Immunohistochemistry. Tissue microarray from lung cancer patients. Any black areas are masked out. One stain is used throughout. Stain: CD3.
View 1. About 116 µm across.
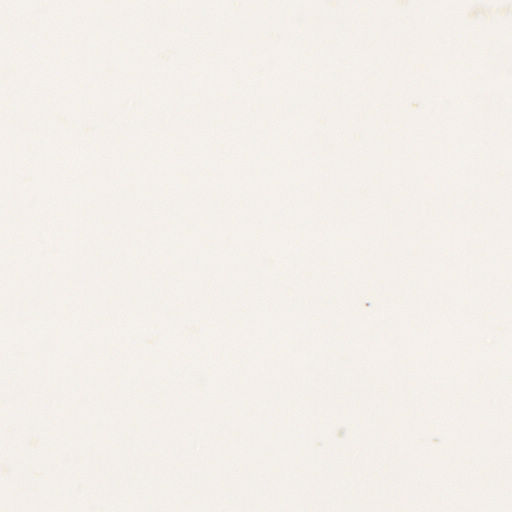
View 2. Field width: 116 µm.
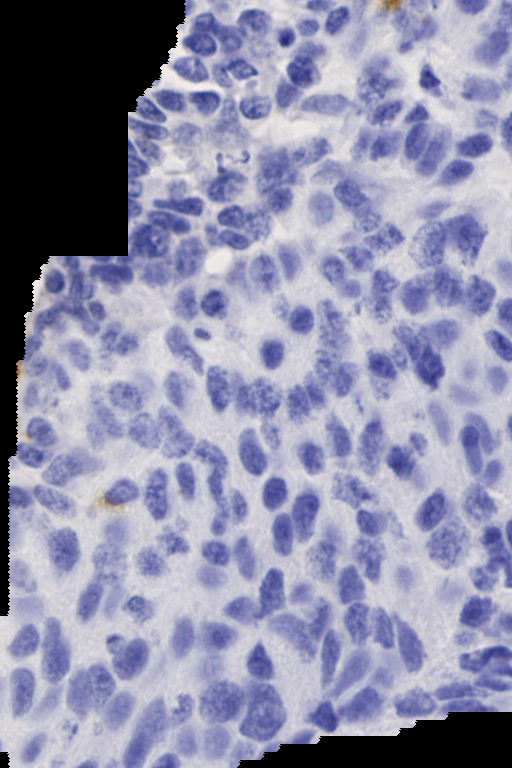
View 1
Background.
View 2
The field consists mainly of tumor tissue.